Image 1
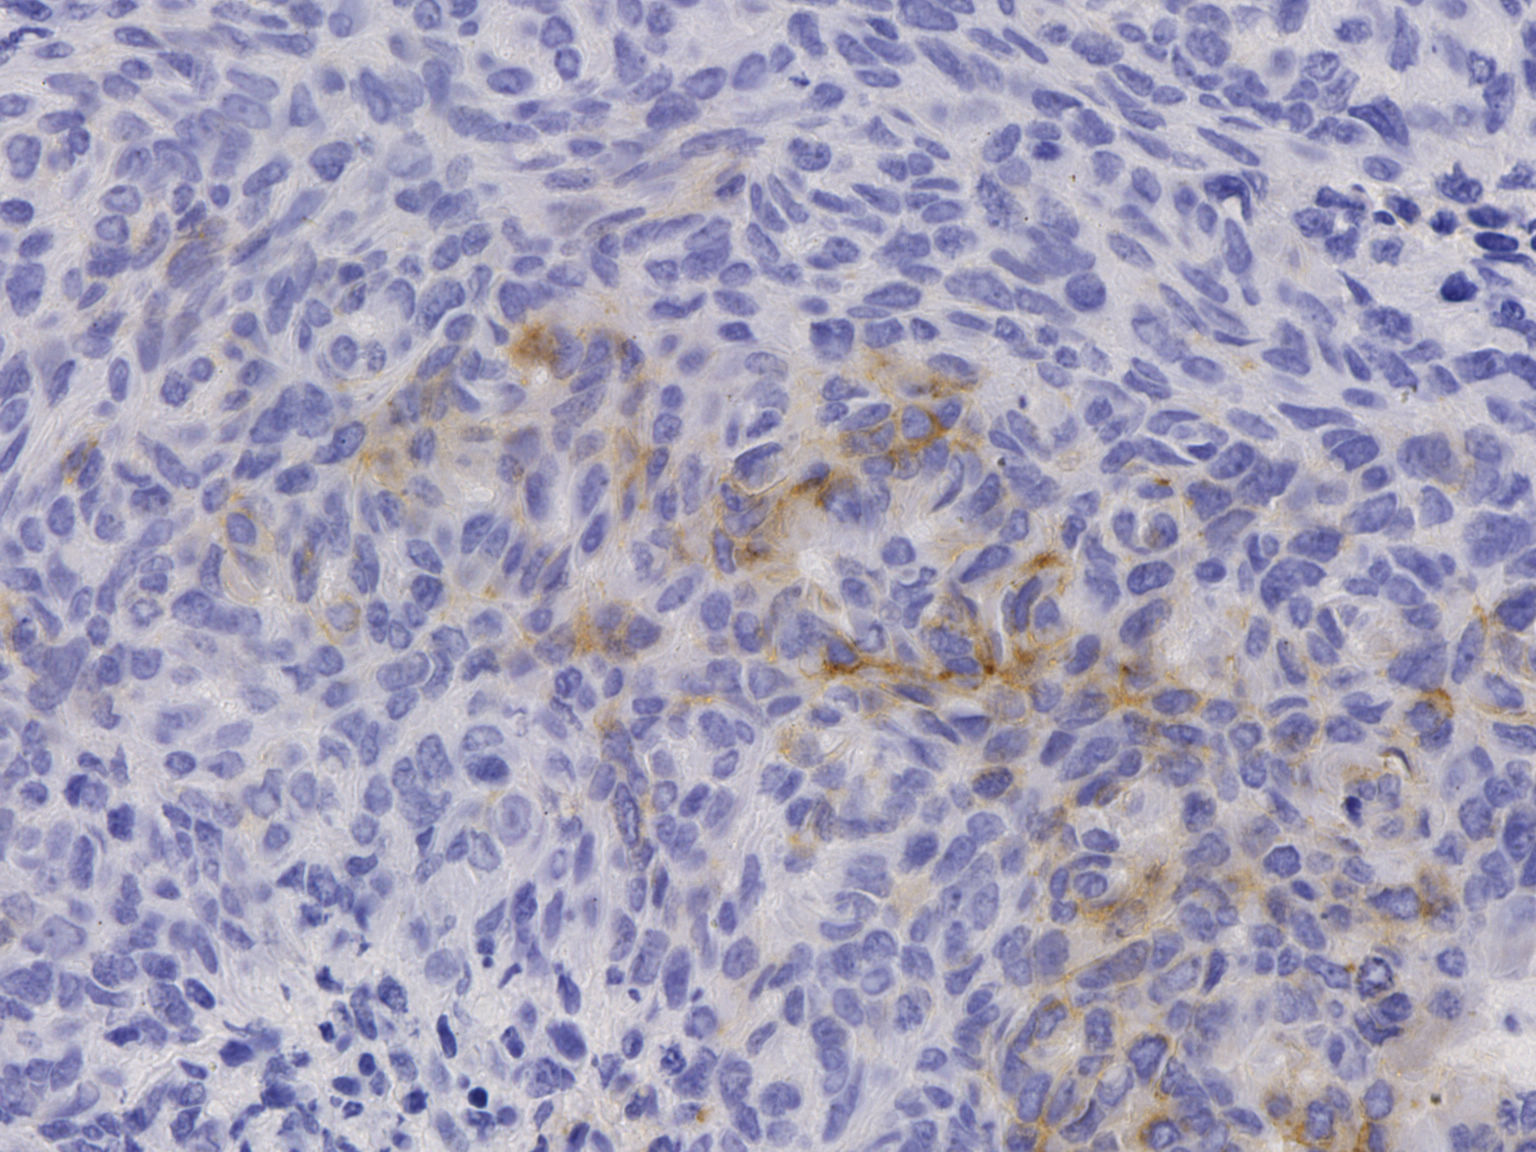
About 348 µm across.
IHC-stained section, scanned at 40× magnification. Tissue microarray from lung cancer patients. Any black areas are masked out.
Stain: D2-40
Tissue: tumor
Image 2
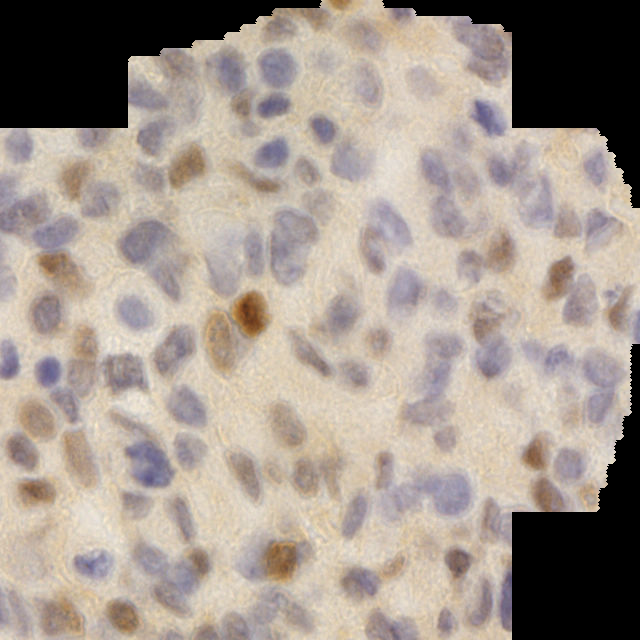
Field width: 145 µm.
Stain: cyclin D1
Tissue: tumor